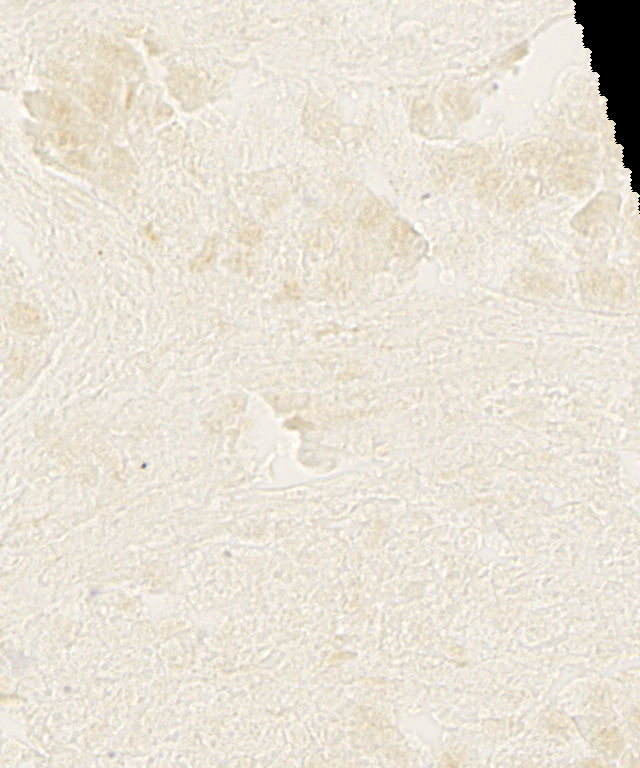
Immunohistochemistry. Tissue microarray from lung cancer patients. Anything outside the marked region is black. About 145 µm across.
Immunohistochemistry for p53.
The field consists mainly of necrotic tissue.